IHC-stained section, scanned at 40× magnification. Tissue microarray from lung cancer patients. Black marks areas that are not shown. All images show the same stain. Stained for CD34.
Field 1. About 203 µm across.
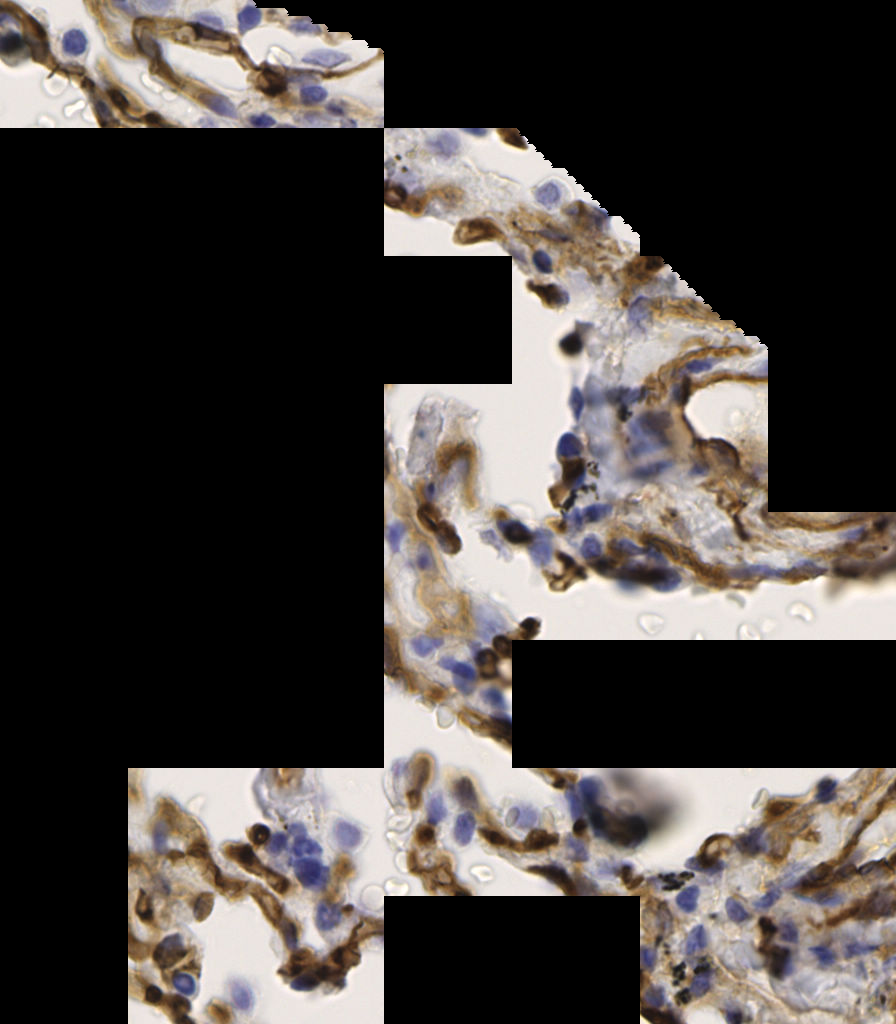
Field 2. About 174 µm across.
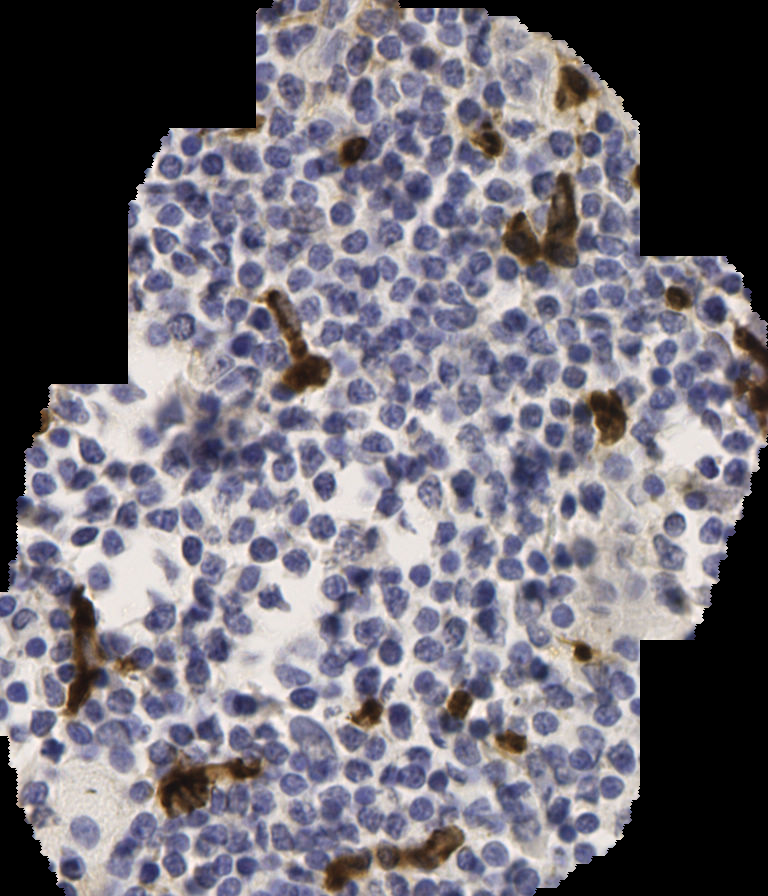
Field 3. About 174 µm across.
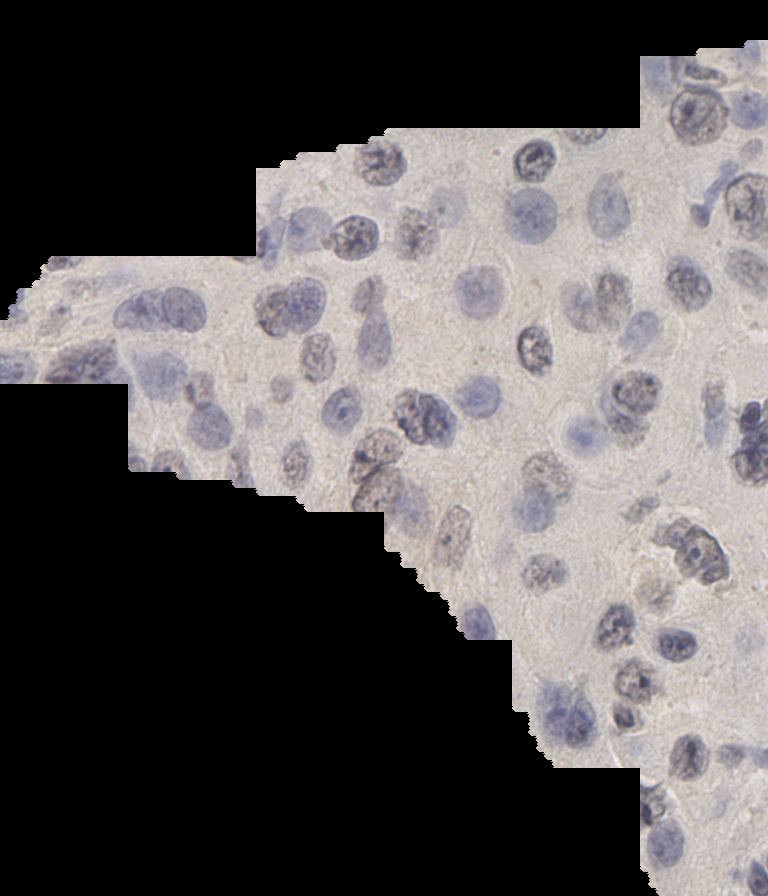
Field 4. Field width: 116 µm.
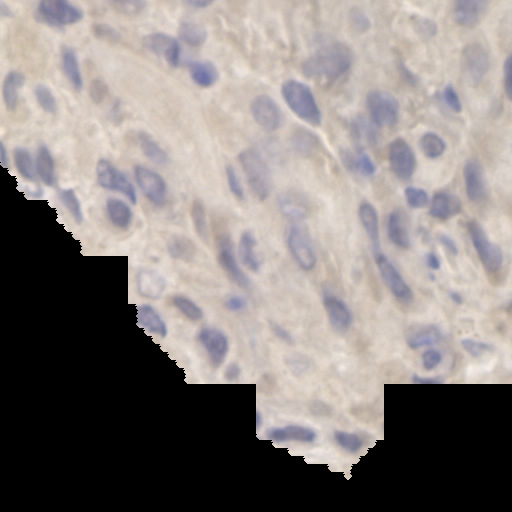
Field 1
{"tissue": "alveoli"}
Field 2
{"tissue": "immune cells"}
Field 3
{"tissue": "tumor"}
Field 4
{"tissue": "tumor"}